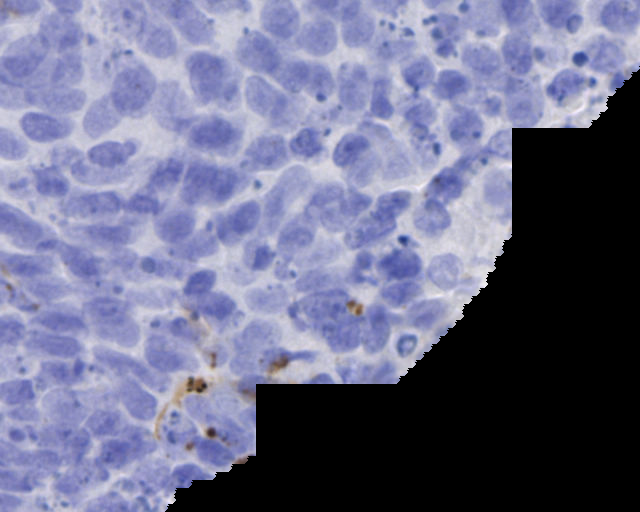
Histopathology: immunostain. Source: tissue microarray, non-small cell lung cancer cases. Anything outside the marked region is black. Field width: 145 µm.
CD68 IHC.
{"tissue": "tumor"}